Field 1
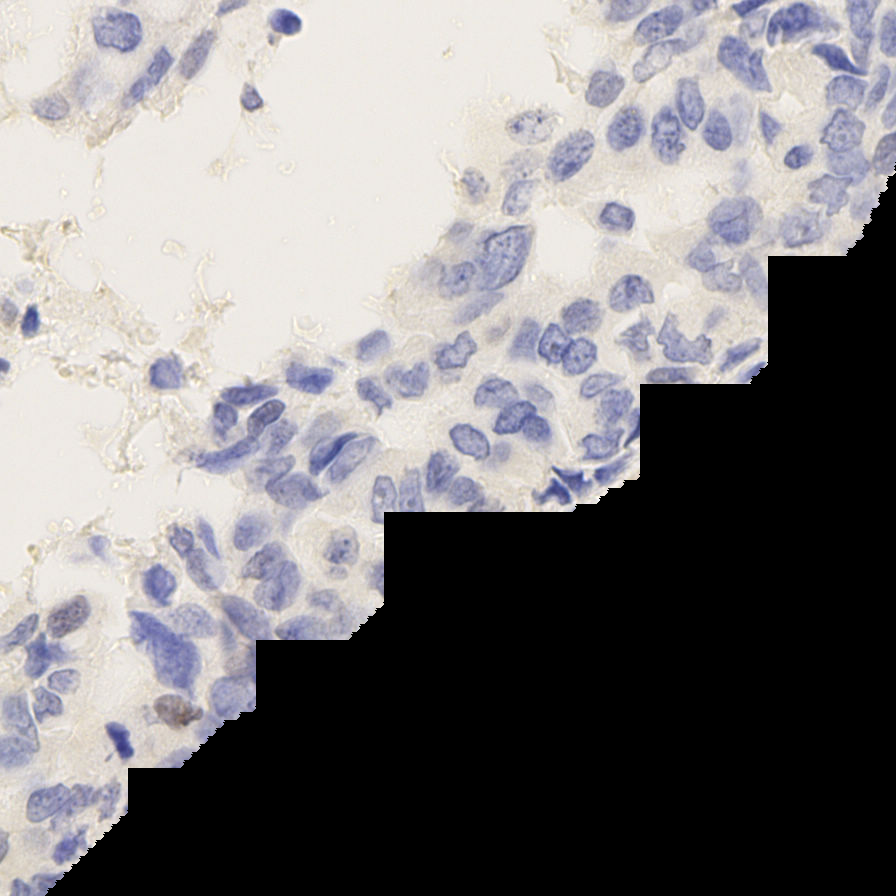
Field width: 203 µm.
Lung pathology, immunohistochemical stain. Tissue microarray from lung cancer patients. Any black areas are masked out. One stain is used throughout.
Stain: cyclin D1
Tissue: tumor
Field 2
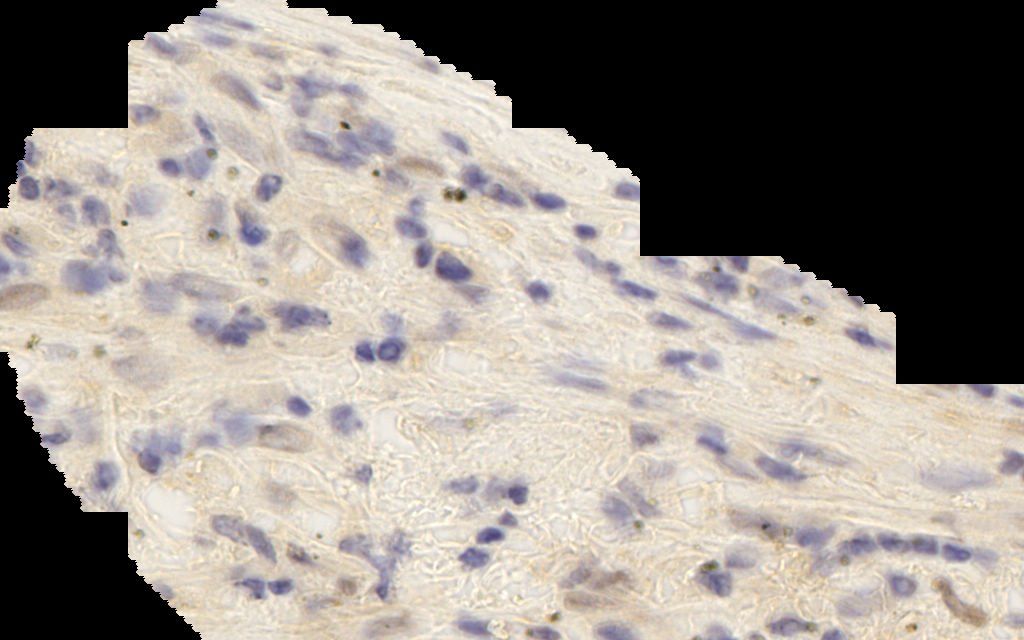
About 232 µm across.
Tissue: stroma